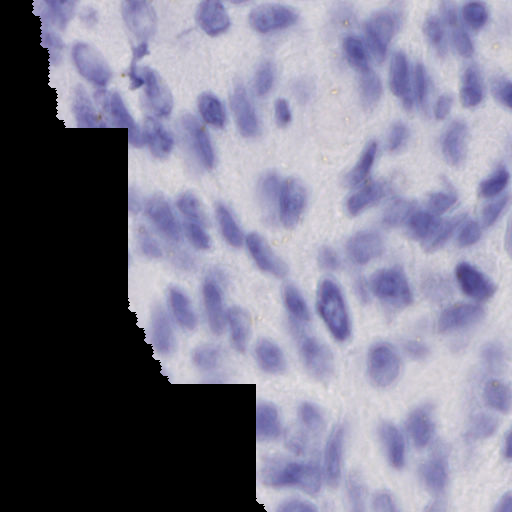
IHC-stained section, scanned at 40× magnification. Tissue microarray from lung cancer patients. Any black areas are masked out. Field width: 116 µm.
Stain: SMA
Tissue: tumor